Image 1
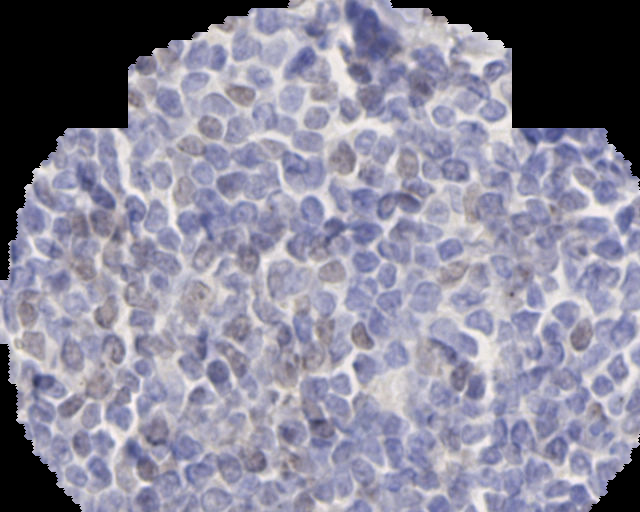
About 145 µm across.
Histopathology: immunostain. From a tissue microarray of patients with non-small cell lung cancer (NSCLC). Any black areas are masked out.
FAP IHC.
The region was marked as immune cells.
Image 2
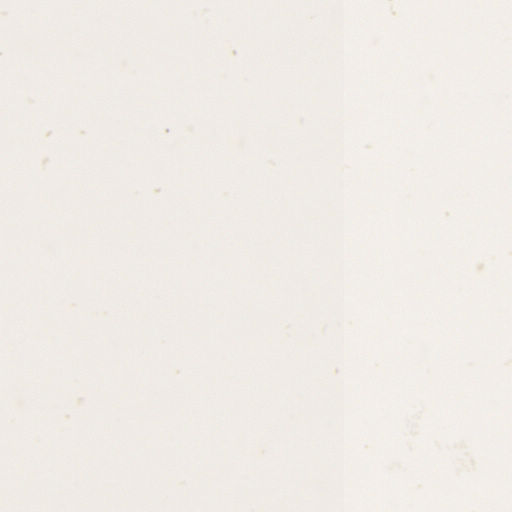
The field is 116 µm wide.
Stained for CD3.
Labeled "background".
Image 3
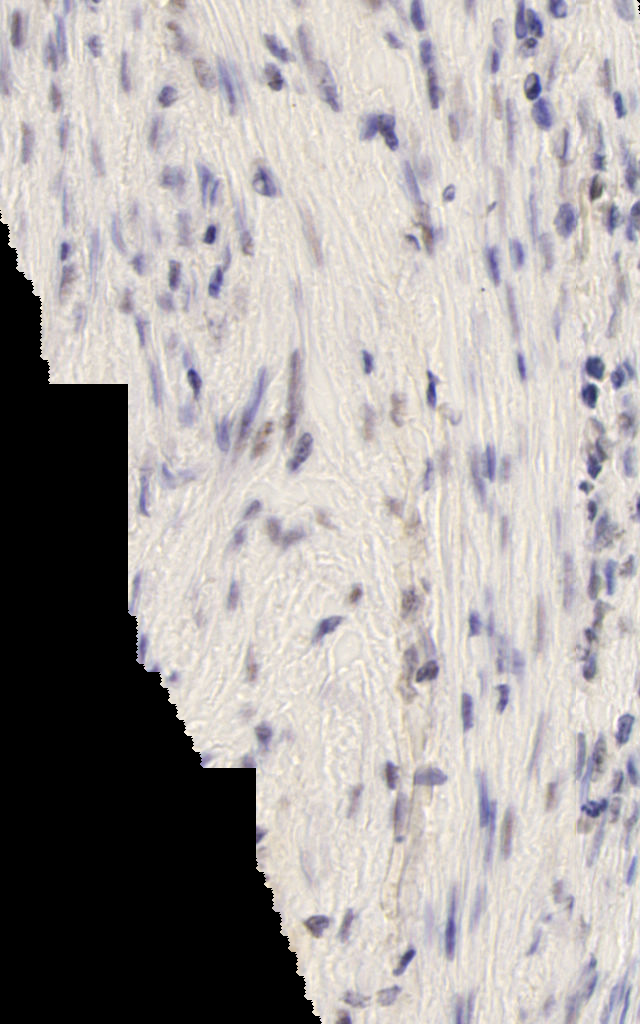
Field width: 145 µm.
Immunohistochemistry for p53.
Tissue type: stromal tissue.
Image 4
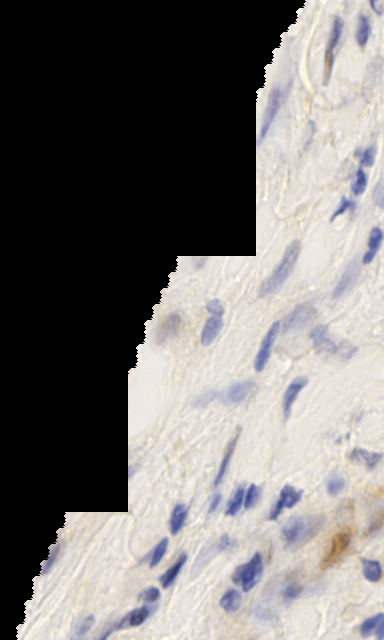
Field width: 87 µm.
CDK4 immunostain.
The region was marked as stromal tissue.